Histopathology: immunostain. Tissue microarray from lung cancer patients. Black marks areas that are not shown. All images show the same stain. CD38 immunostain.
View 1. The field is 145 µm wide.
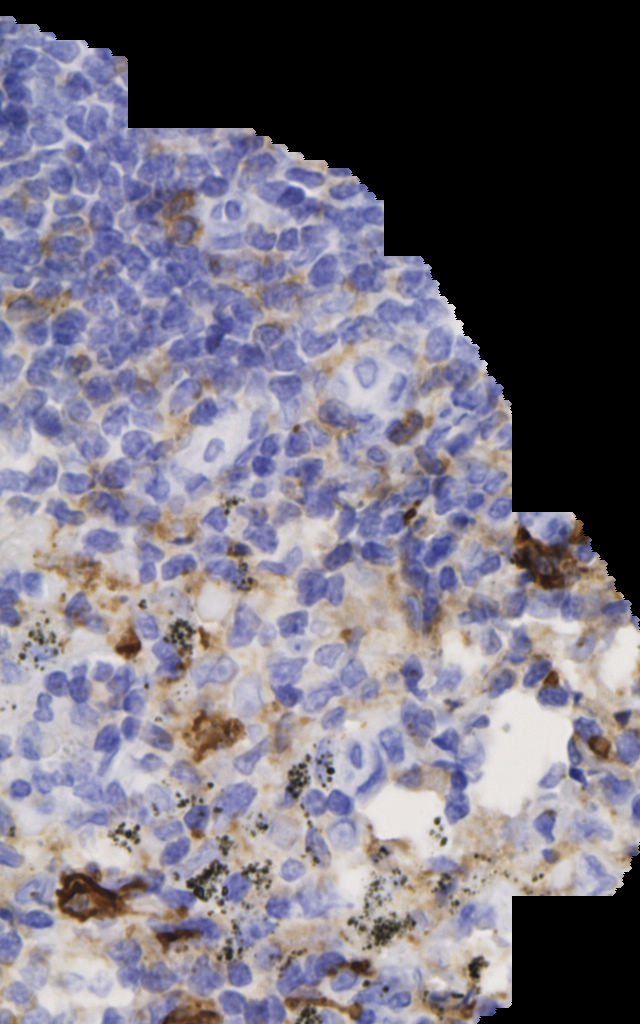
The field consists mainly of immune cells.
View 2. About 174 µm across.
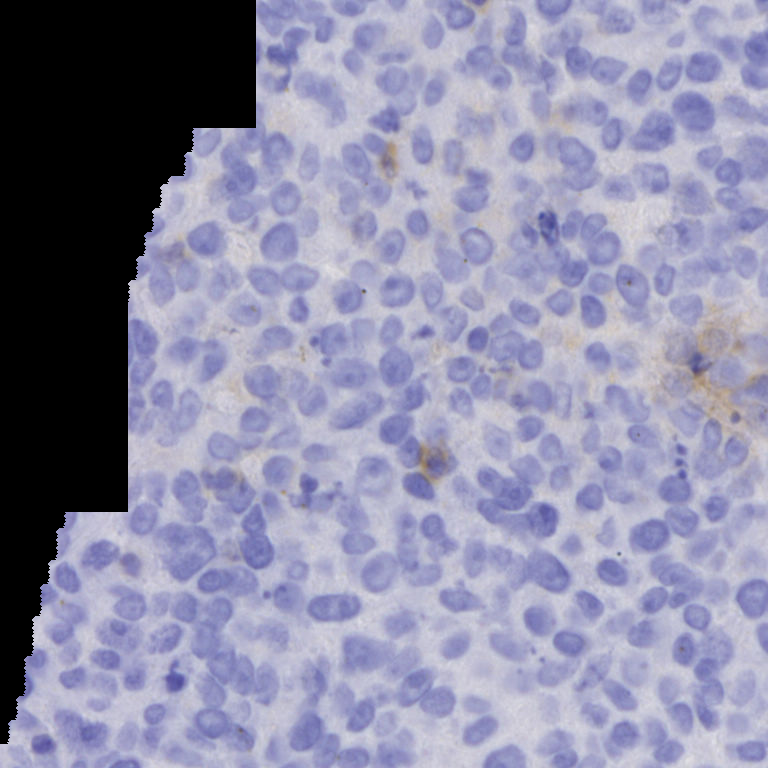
The region was marked as tumor.
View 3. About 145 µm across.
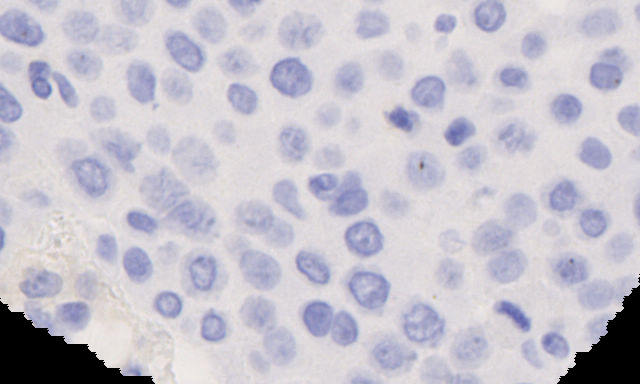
The region was marked as tumor.